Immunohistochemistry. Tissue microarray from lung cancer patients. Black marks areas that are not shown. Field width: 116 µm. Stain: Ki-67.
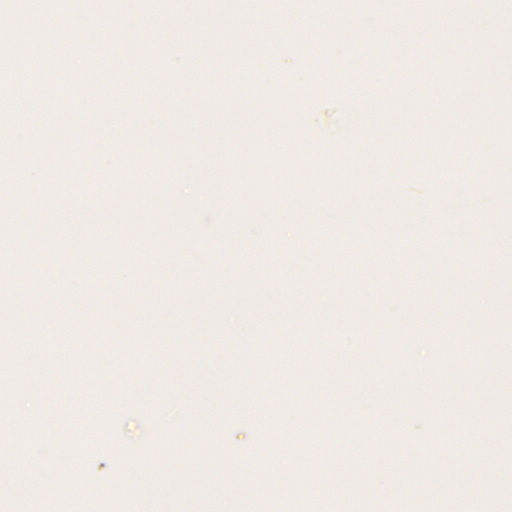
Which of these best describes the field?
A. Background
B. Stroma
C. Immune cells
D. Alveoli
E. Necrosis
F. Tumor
A. Background